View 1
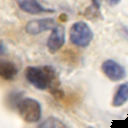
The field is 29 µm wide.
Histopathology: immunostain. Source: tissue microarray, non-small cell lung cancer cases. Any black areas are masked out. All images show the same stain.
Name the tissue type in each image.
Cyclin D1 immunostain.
Alveoli.
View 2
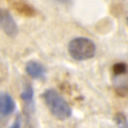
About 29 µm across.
Alveoli.
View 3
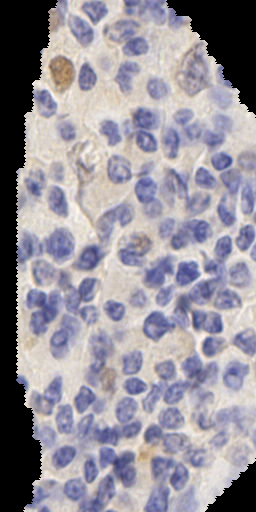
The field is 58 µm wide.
Immune cells.
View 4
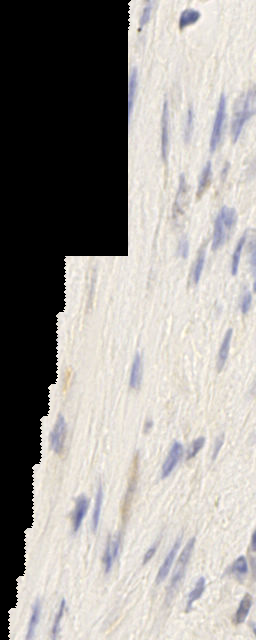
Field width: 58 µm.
Stromal tissue.